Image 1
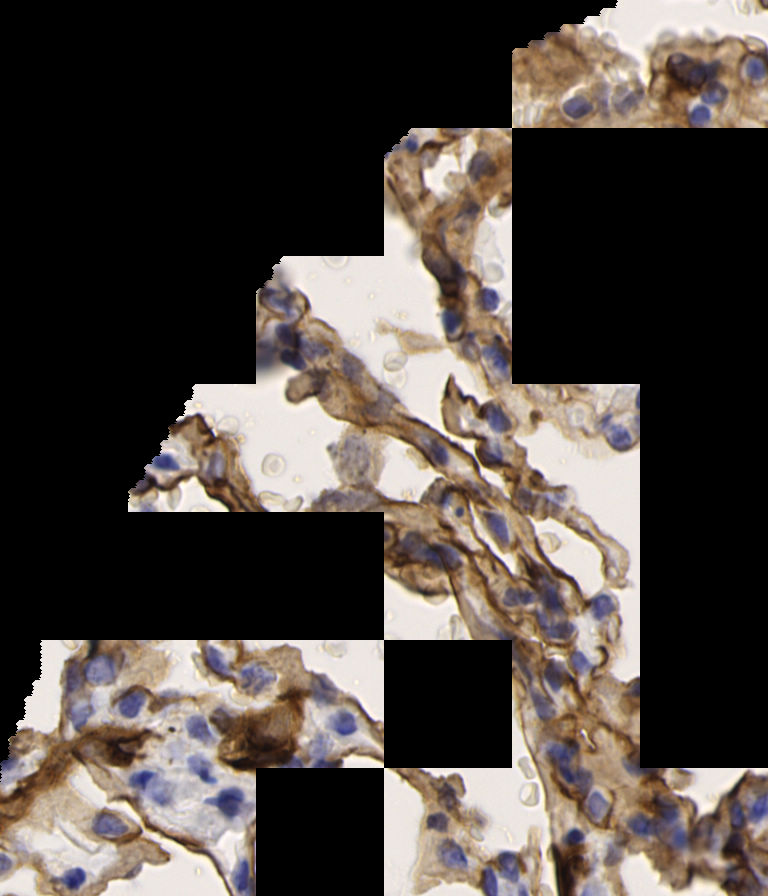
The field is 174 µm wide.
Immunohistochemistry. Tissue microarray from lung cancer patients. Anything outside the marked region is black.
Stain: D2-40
Tissue: alveoli
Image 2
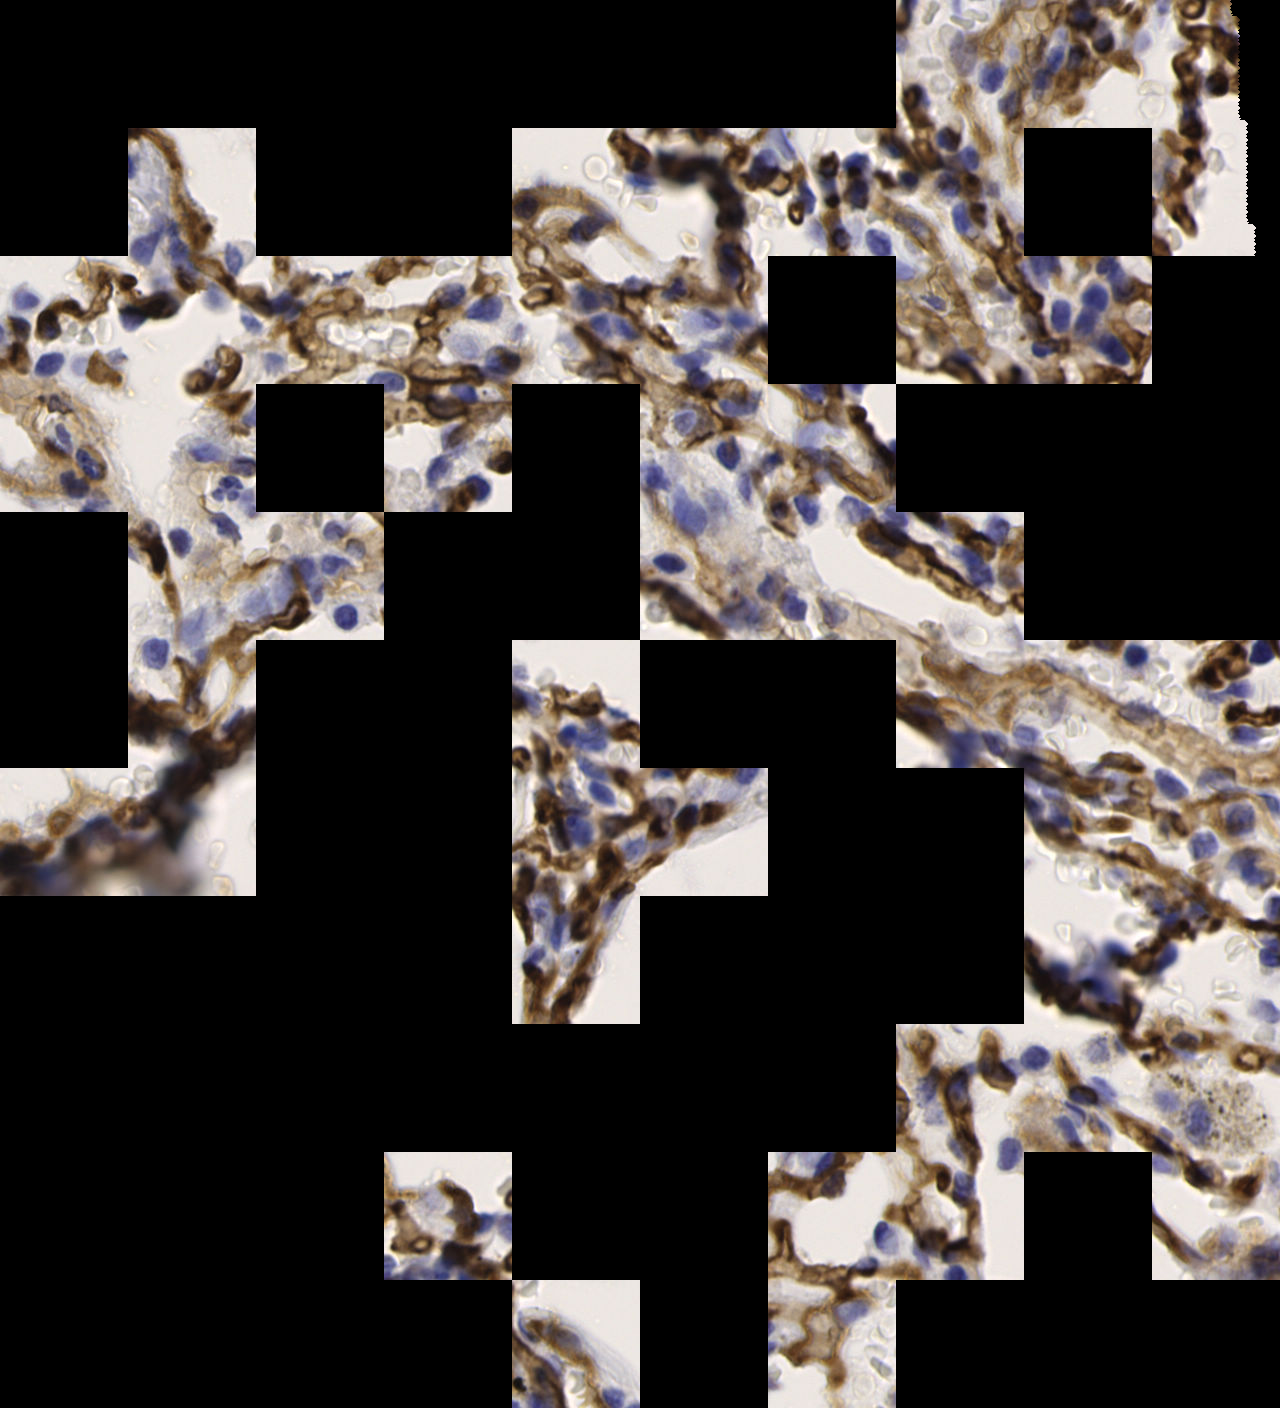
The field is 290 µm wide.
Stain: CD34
Tissue: alveoli